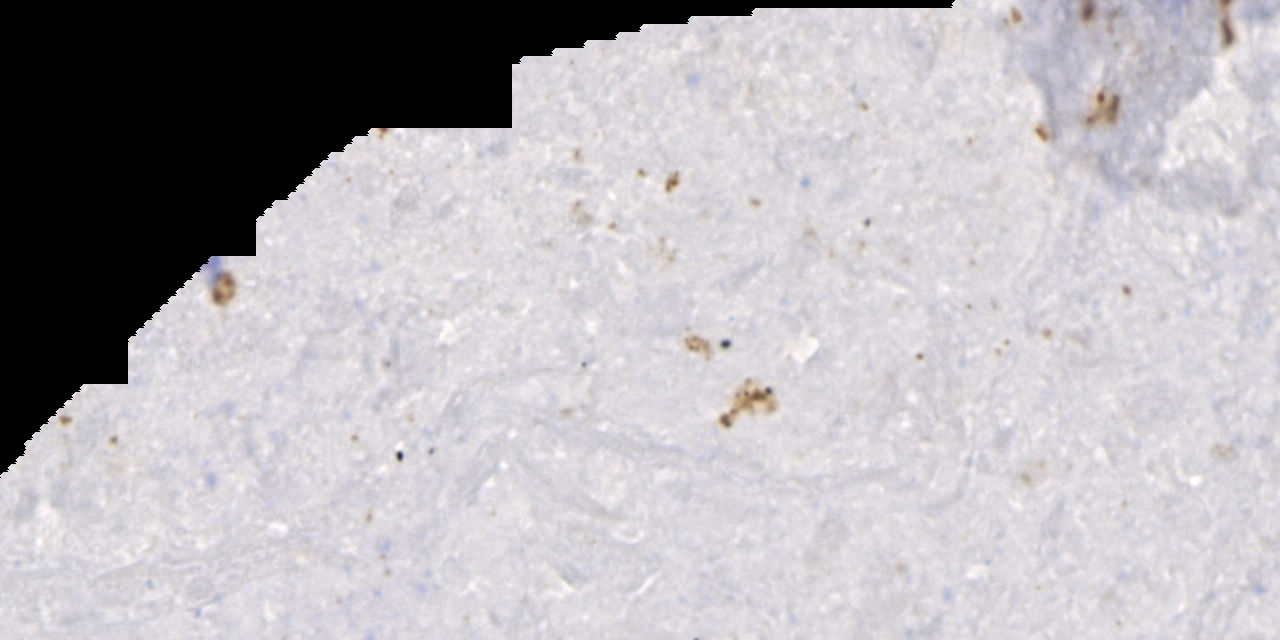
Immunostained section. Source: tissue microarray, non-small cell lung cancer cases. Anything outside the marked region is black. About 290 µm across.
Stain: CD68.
{"tissue": "necrosis"}